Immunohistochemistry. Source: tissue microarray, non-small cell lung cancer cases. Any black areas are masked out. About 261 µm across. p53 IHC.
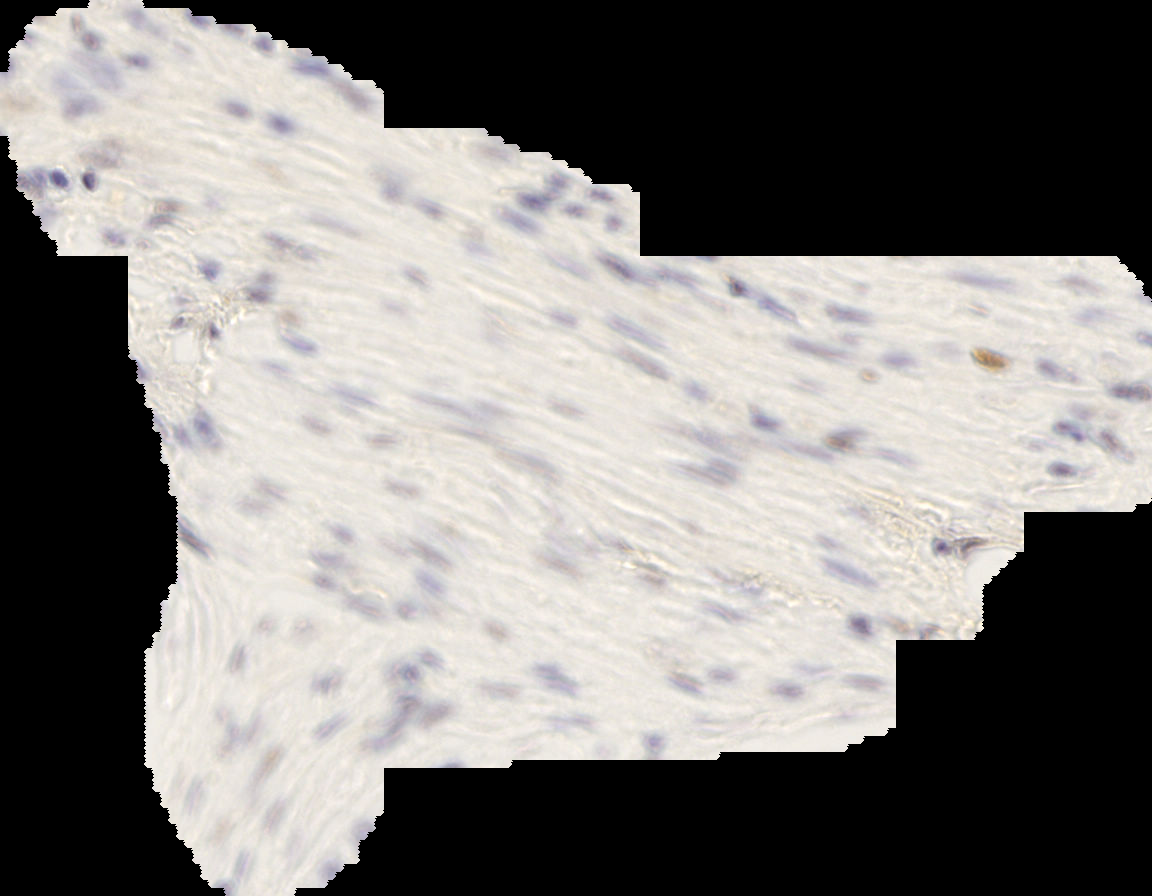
{"tissue": "stroma"}